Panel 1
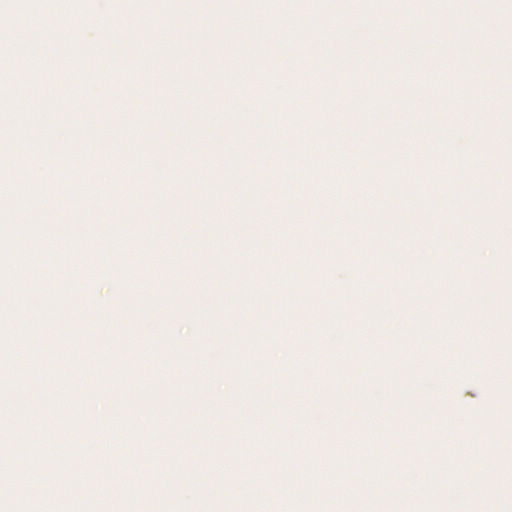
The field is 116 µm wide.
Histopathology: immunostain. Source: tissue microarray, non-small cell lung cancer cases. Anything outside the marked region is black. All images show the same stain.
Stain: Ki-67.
Background.
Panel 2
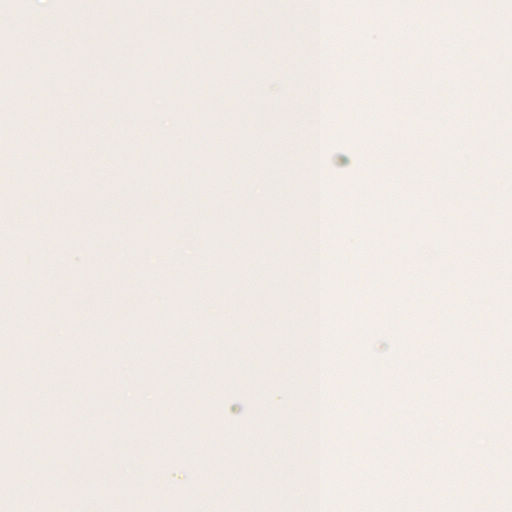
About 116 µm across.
Background.